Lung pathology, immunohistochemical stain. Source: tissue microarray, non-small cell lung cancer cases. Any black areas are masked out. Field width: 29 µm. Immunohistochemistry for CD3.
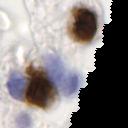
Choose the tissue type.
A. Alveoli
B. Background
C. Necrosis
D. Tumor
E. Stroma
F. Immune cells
A. Alveoli